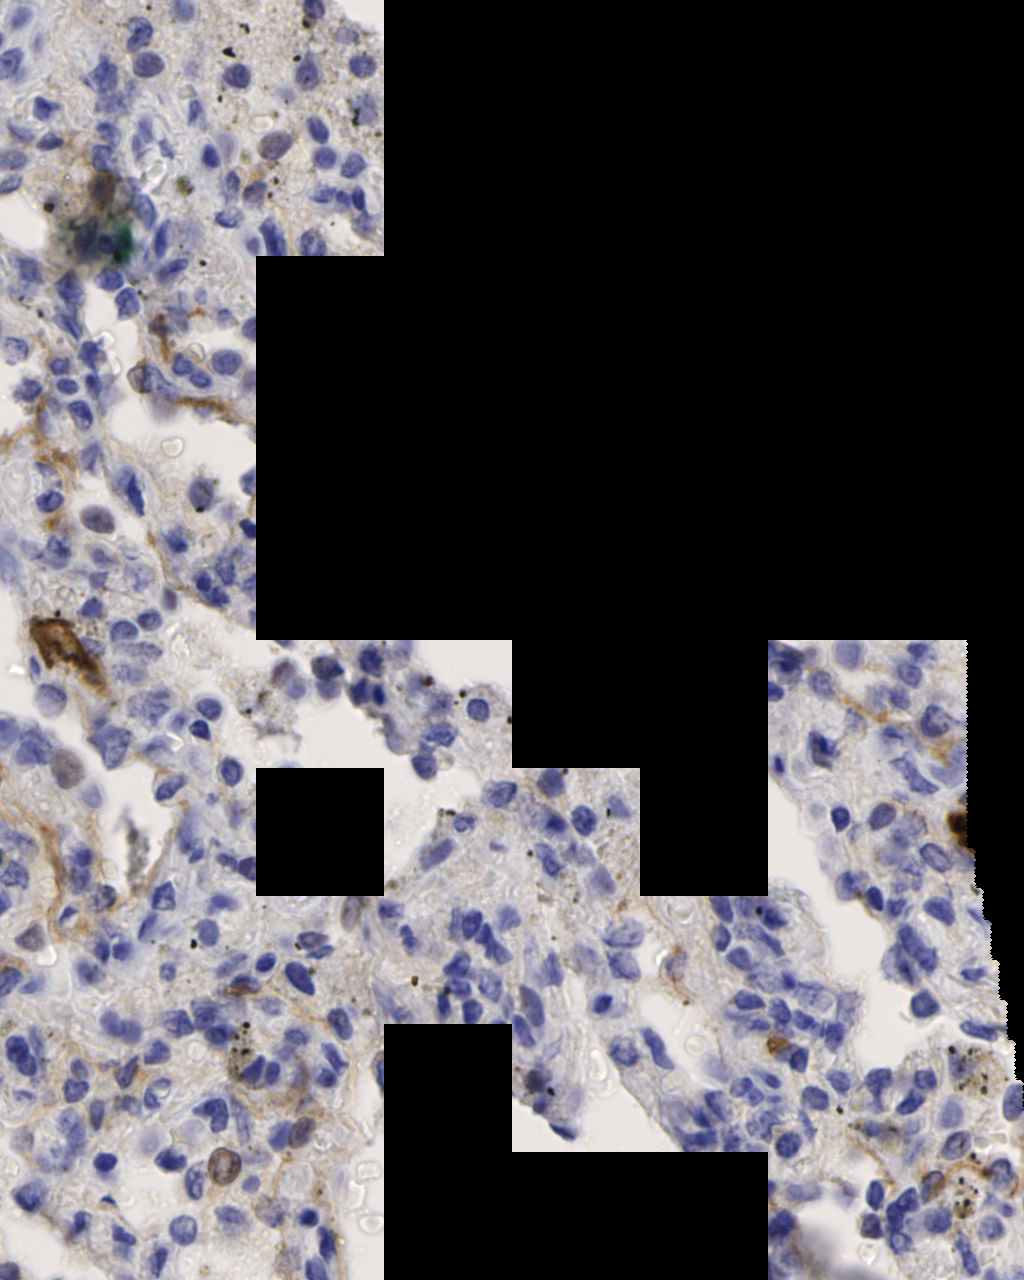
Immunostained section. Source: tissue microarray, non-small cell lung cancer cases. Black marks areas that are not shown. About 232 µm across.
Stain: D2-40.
Alveoli.